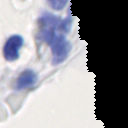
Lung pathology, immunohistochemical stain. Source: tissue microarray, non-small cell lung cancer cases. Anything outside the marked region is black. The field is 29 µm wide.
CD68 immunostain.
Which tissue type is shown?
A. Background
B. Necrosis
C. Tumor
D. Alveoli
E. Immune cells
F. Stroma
D. Alveoli